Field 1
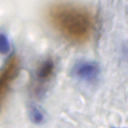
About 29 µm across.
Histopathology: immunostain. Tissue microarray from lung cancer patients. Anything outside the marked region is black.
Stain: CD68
Tissue: alveoli
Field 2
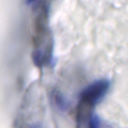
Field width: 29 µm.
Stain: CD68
Tissue: alveoli